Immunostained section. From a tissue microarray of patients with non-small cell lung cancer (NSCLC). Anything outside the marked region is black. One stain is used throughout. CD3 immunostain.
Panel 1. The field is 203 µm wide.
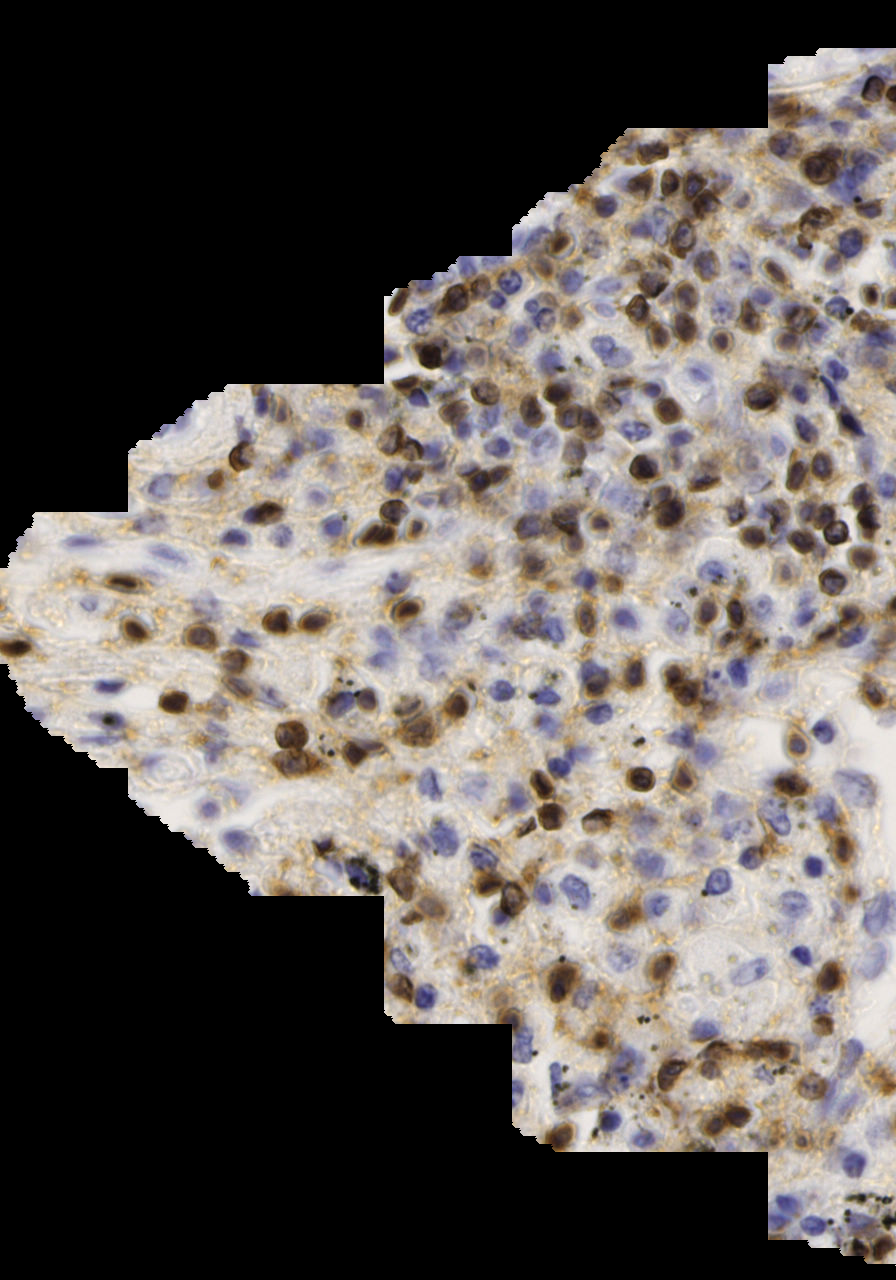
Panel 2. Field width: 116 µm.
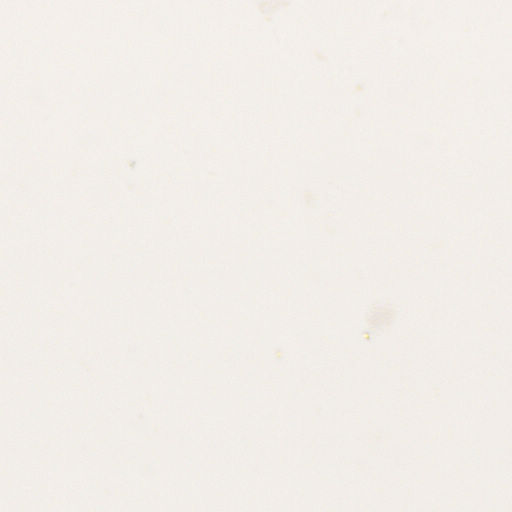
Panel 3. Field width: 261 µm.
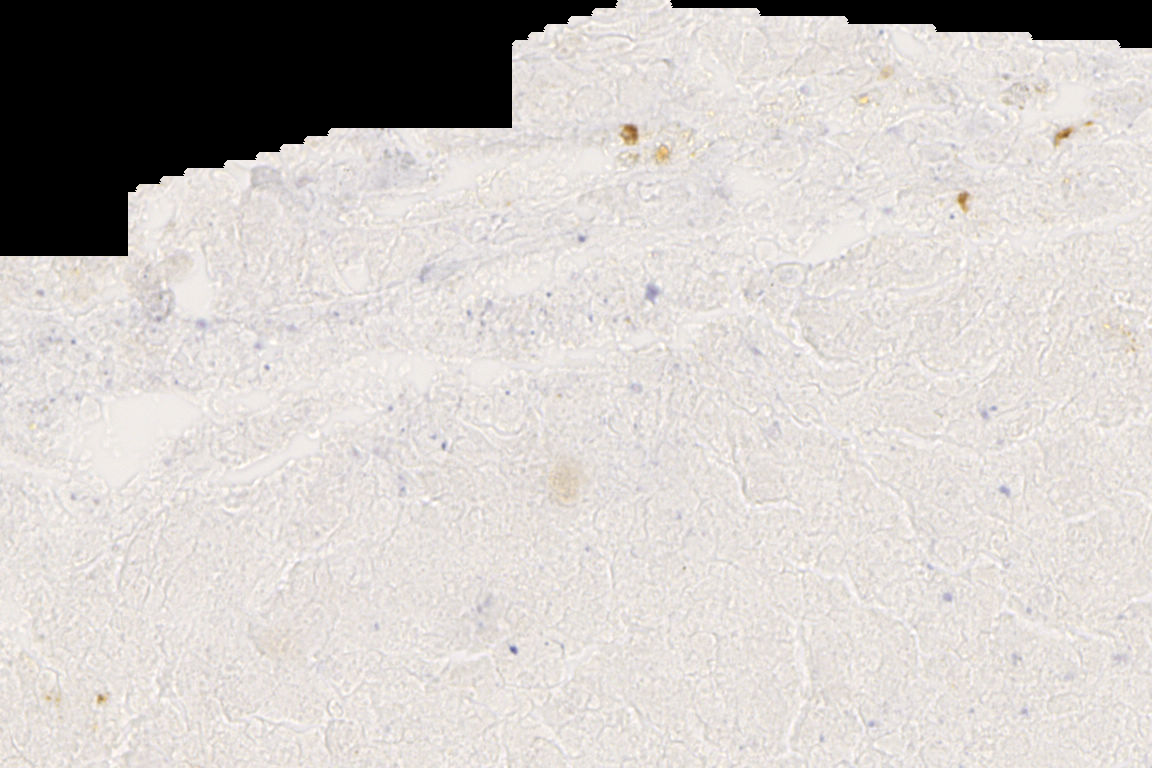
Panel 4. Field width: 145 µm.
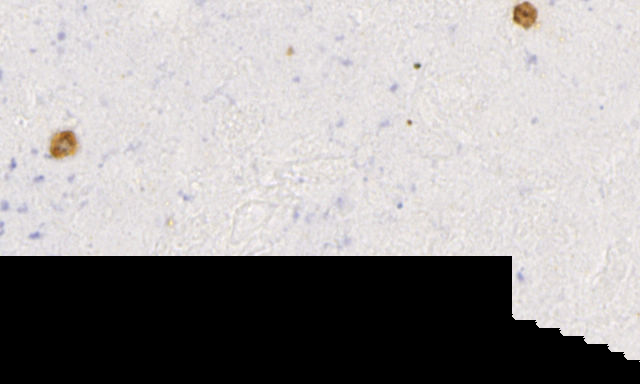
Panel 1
This field shows immune cells.
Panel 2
Labeled "background".
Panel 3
Tissue type: necrosis.
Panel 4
The region was marked as necrosis.